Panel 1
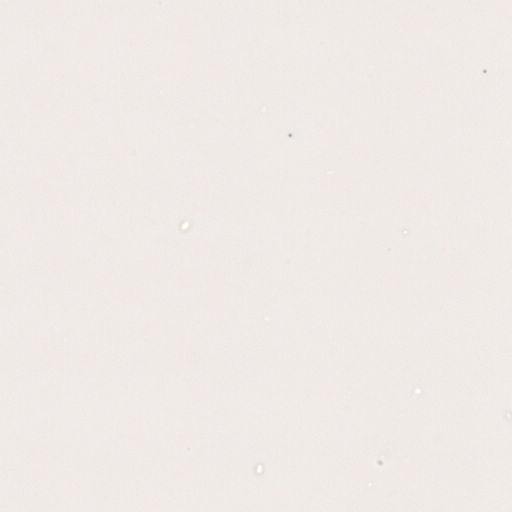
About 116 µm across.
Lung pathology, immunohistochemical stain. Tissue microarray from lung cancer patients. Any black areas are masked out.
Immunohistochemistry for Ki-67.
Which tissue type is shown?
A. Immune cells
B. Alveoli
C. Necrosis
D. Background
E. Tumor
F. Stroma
D. Background
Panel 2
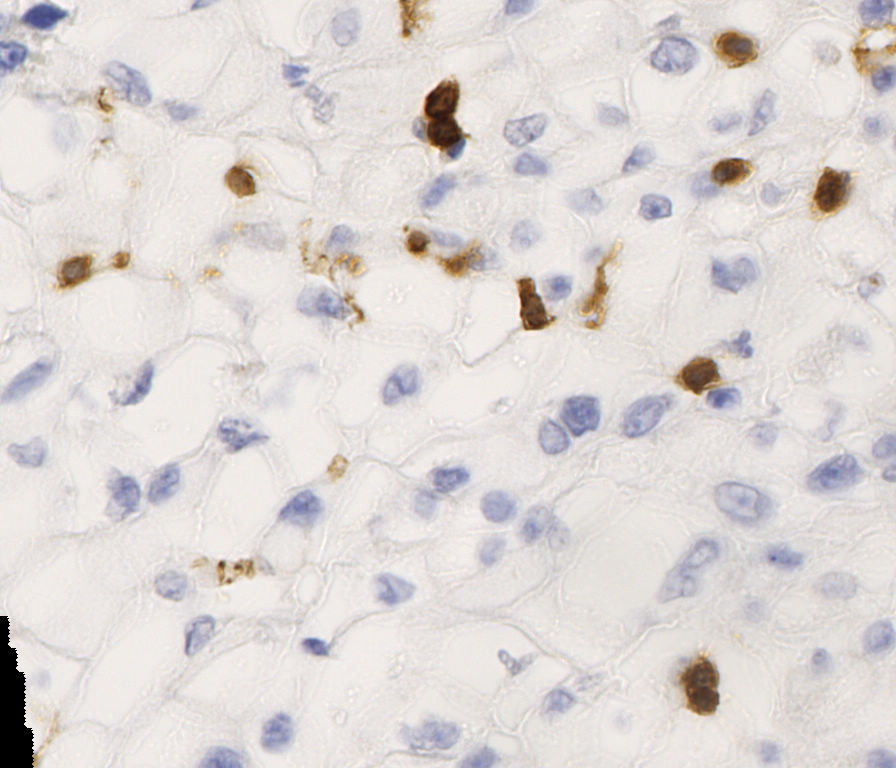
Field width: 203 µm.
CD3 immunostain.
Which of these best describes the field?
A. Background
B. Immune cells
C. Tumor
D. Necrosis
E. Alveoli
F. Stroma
C. Tumor